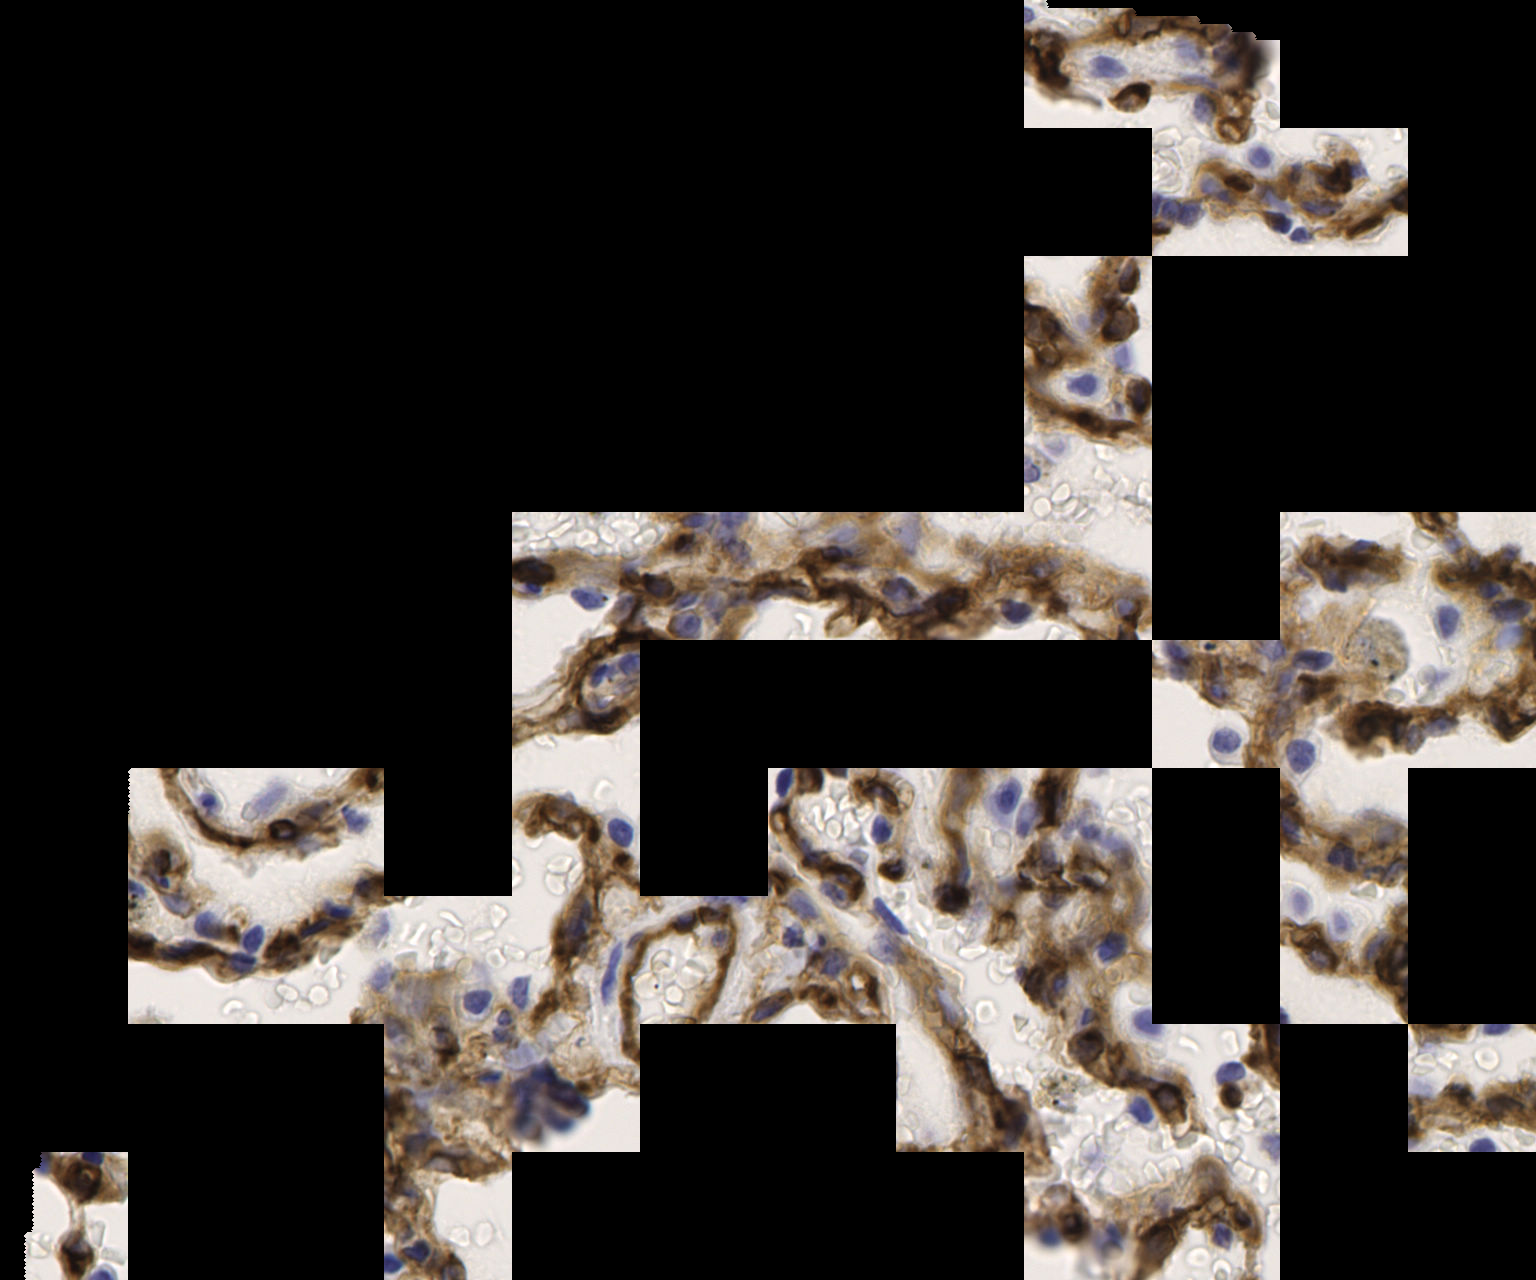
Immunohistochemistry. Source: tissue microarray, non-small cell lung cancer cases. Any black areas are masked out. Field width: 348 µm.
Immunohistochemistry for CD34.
The field consists mainly of alveolar tissue.